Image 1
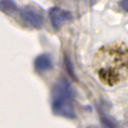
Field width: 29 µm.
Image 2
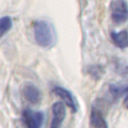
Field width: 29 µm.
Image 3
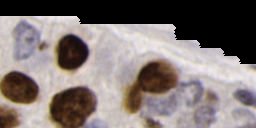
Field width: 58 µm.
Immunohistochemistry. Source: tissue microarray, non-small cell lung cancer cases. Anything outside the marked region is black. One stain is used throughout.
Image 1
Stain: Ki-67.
Tissue type: alveolar tissue.
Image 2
Tissue type: alveolar tissue.
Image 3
Tissue type: tumor.